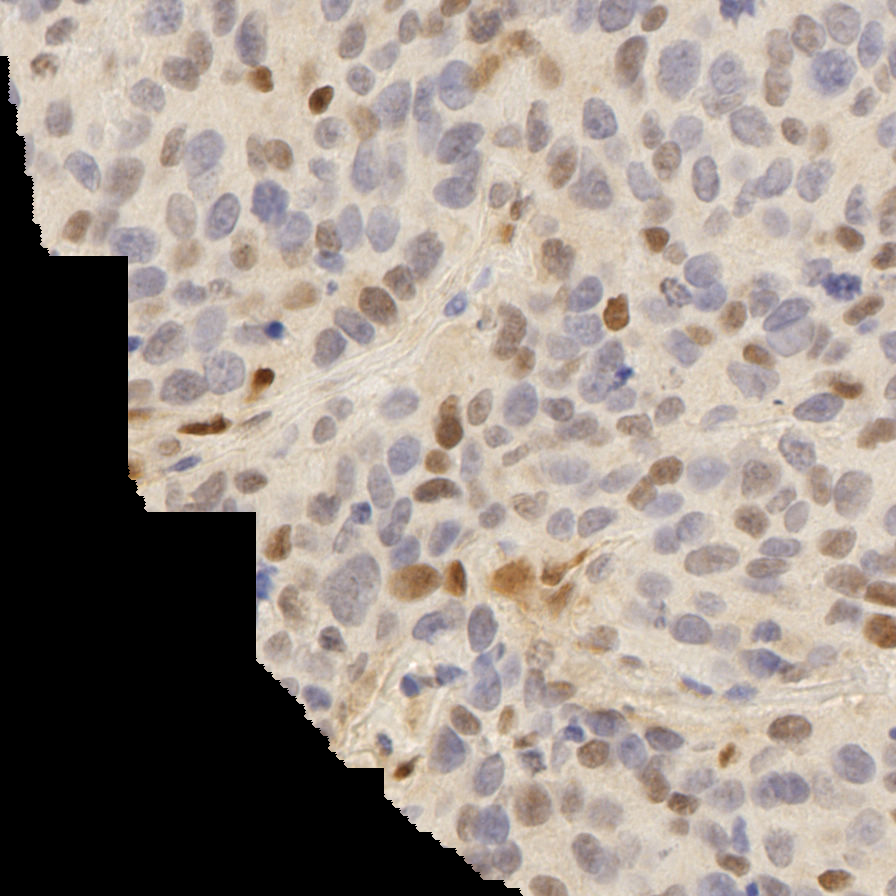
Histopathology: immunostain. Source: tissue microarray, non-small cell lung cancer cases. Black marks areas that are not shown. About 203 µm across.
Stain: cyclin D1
Tissue: tumor